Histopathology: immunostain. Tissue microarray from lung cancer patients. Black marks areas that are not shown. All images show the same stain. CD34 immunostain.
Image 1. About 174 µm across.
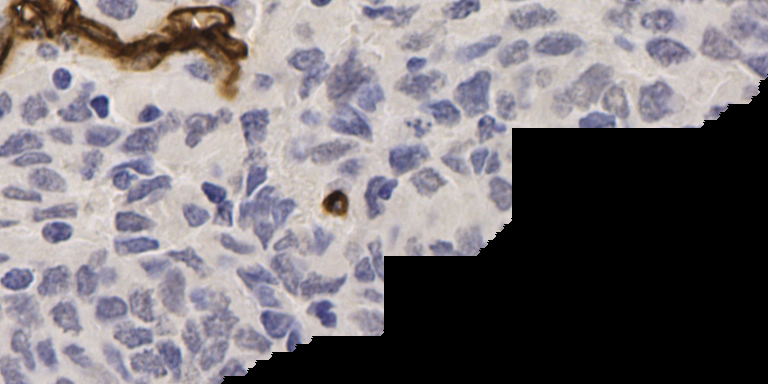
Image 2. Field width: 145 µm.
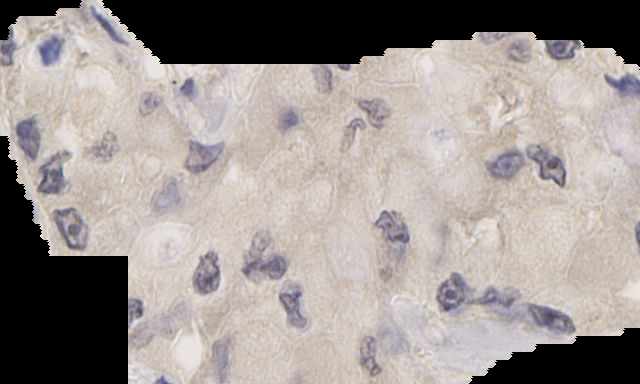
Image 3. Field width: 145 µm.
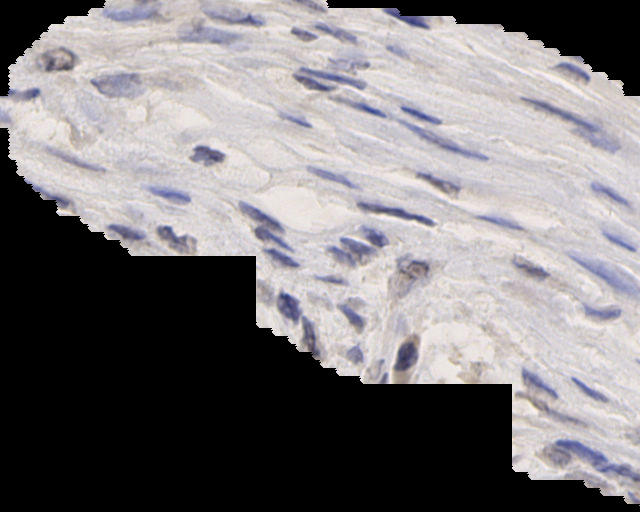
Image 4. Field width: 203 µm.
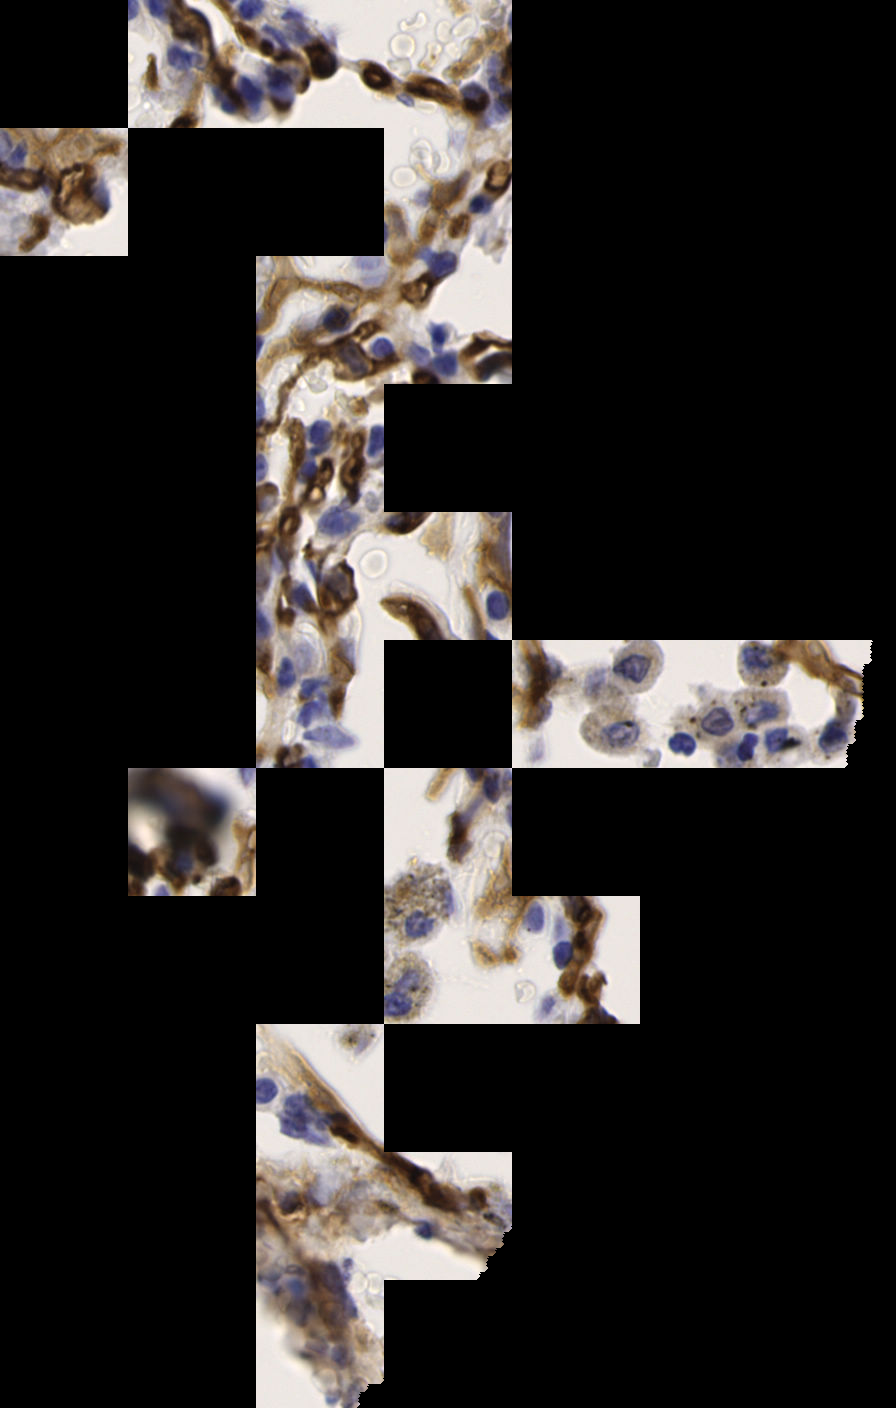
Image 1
Tumor cells.
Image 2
The region was marked as tumor cells.
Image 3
This field shows stromal tissue.
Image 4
This field shows alveoli.